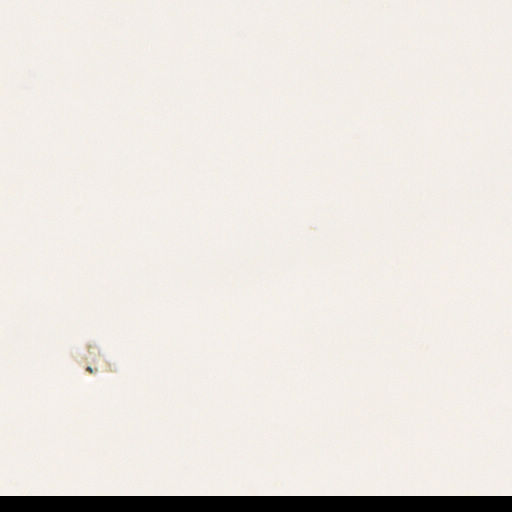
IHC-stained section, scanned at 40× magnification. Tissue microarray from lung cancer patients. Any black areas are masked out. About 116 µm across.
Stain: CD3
Tissue: background